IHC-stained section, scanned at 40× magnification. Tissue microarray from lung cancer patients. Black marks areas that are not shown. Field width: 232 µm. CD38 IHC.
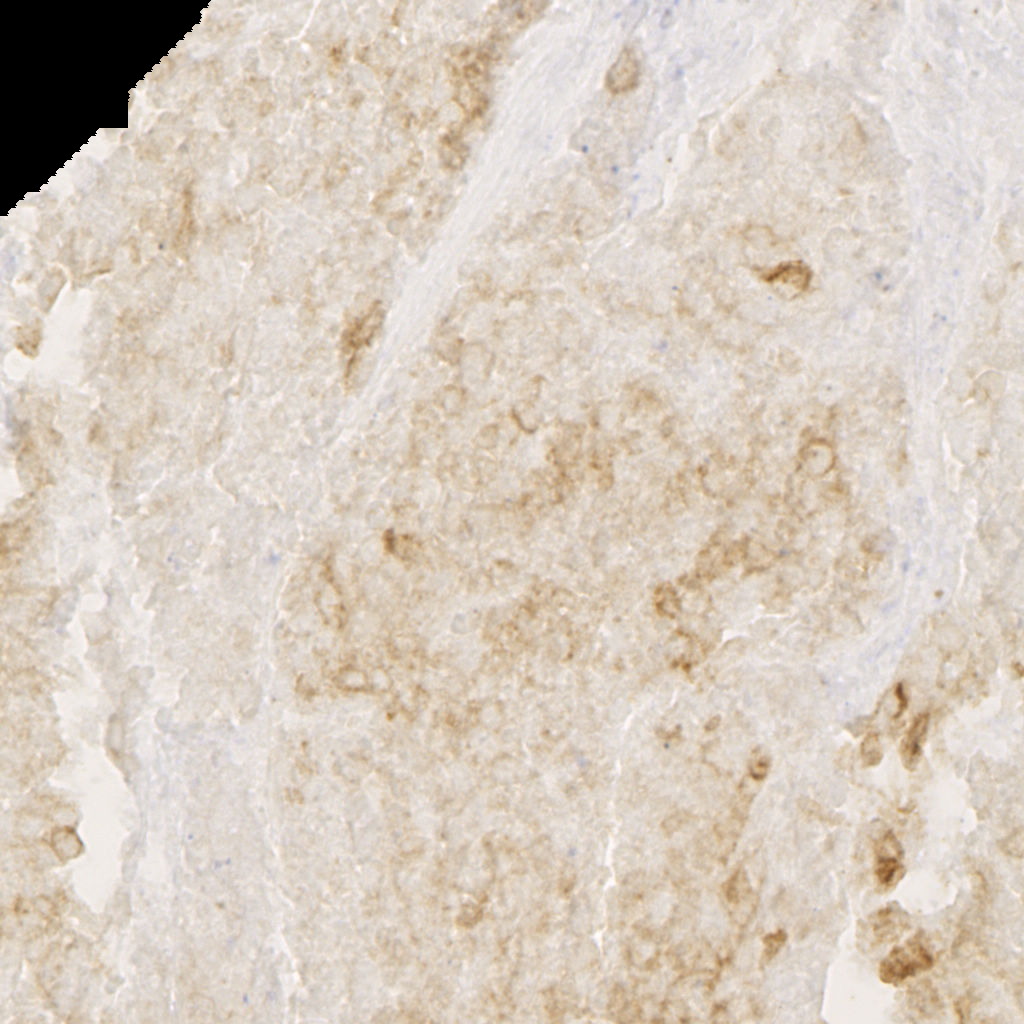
Necrotic tissue.